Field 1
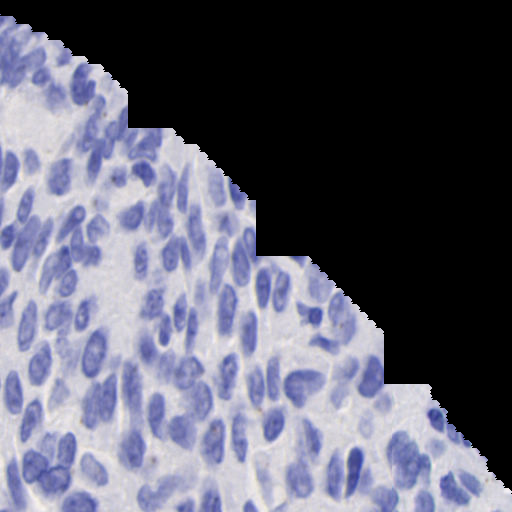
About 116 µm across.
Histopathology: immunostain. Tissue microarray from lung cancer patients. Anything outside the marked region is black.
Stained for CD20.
This field shows tumor tissue.
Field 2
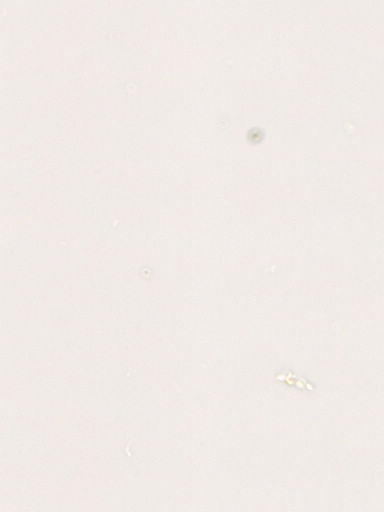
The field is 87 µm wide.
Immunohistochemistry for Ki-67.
Background.
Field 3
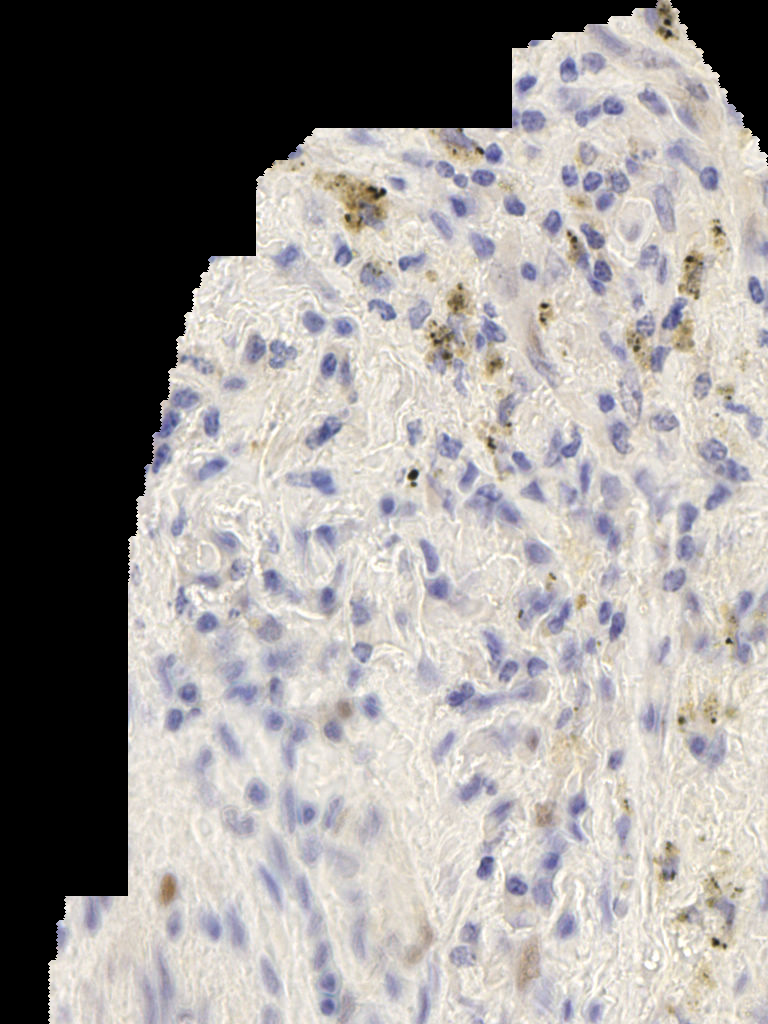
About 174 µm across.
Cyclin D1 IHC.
The field consists mainly of stroma.
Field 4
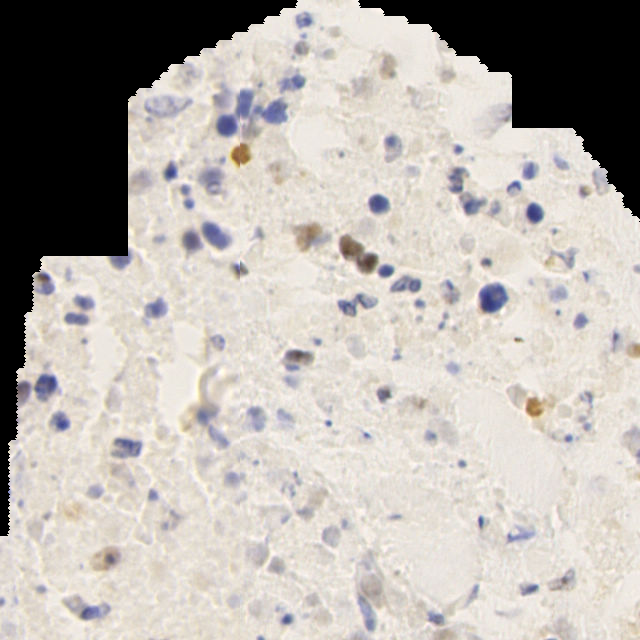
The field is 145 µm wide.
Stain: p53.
Stroma.